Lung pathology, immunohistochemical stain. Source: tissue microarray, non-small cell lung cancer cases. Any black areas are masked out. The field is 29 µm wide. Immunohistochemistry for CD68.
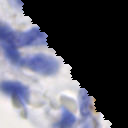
Predominantly alveolar tissue.